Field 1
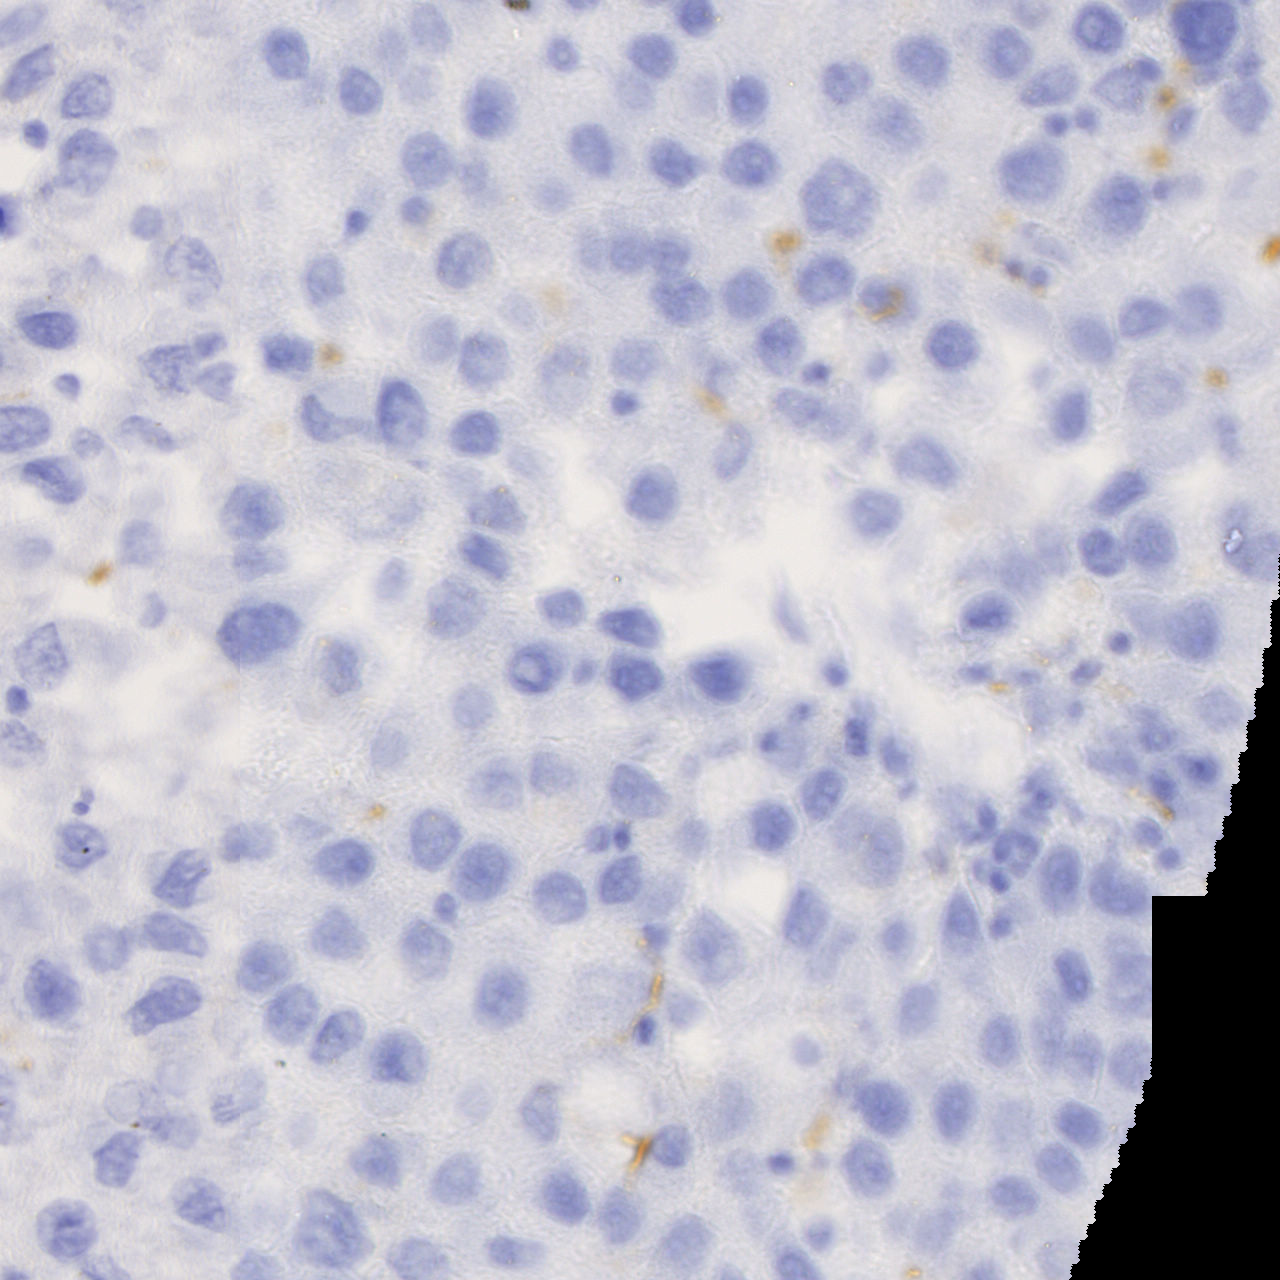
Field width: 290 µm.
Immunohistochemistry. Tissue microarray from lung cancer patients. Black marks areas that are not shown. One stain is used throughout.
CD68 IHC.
Tissue type: tumor.
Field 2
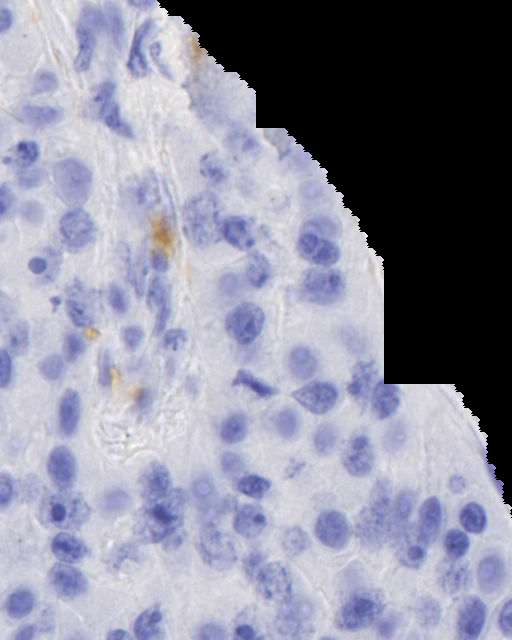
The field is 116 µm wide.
This field shows tumor.
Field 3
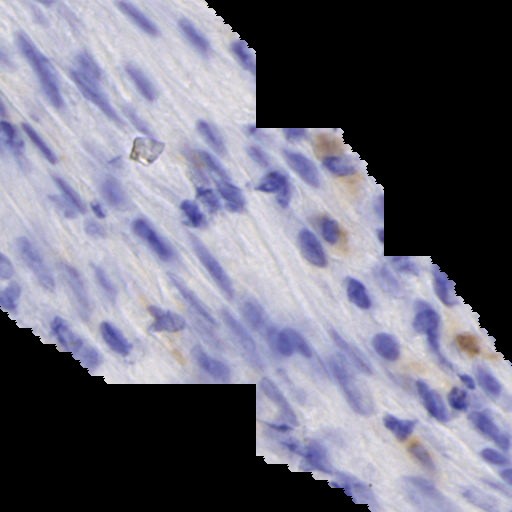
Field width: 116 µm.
The field consists mainly of stroma.